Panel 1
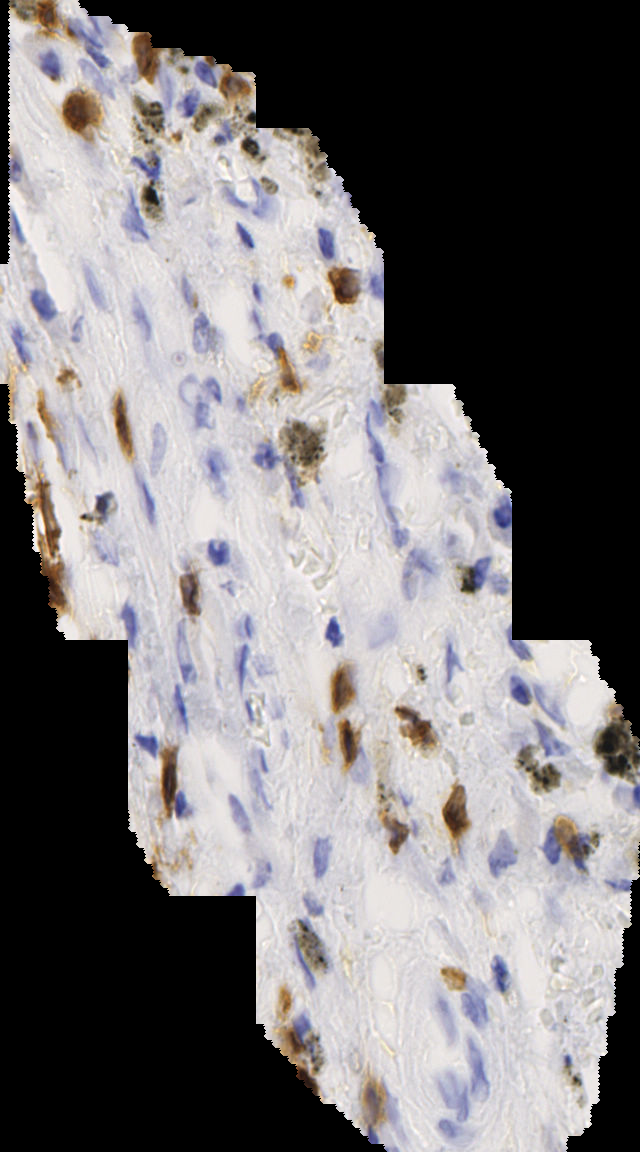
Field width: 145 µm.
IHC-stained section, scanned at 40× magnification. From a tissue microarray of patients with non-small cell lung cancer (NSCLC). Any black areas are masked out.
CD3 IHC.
The field consists mainly of stroma.
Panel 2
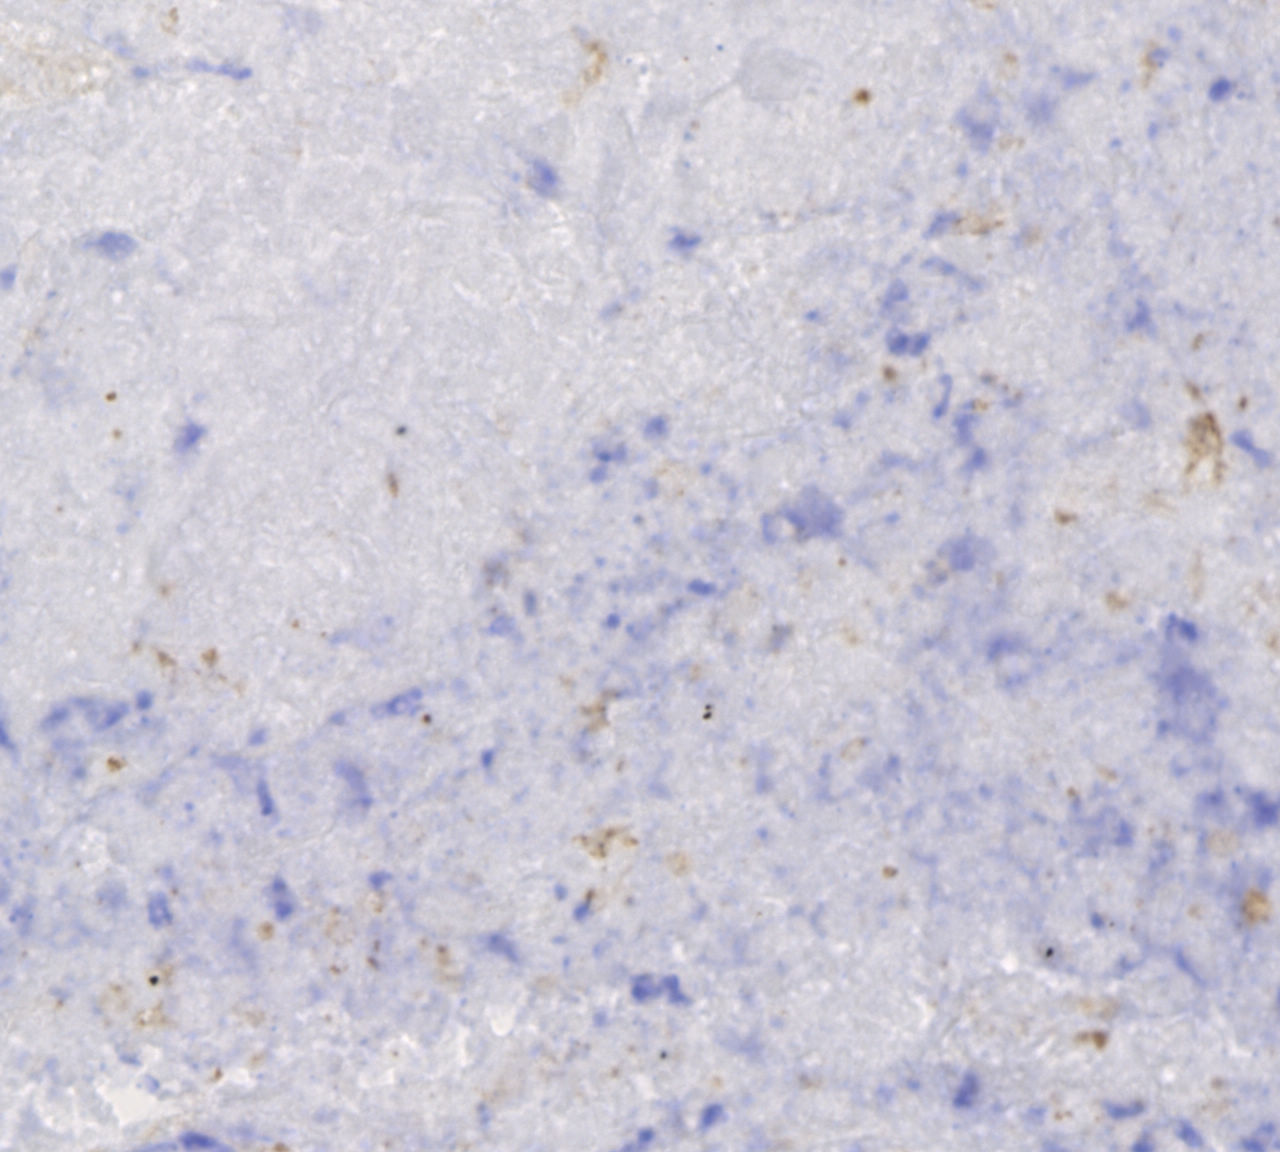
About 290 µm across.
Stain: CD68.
This field shows necrotic tissue.